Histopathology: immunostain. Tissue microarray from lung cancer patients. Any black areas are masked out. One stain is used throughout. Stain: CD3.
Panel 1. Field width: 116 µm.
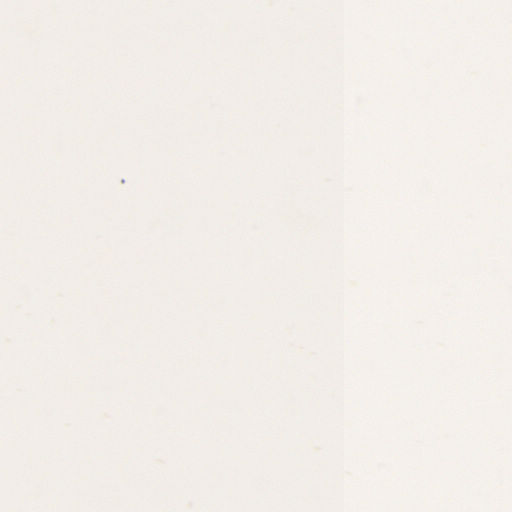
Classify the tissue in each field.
Background.
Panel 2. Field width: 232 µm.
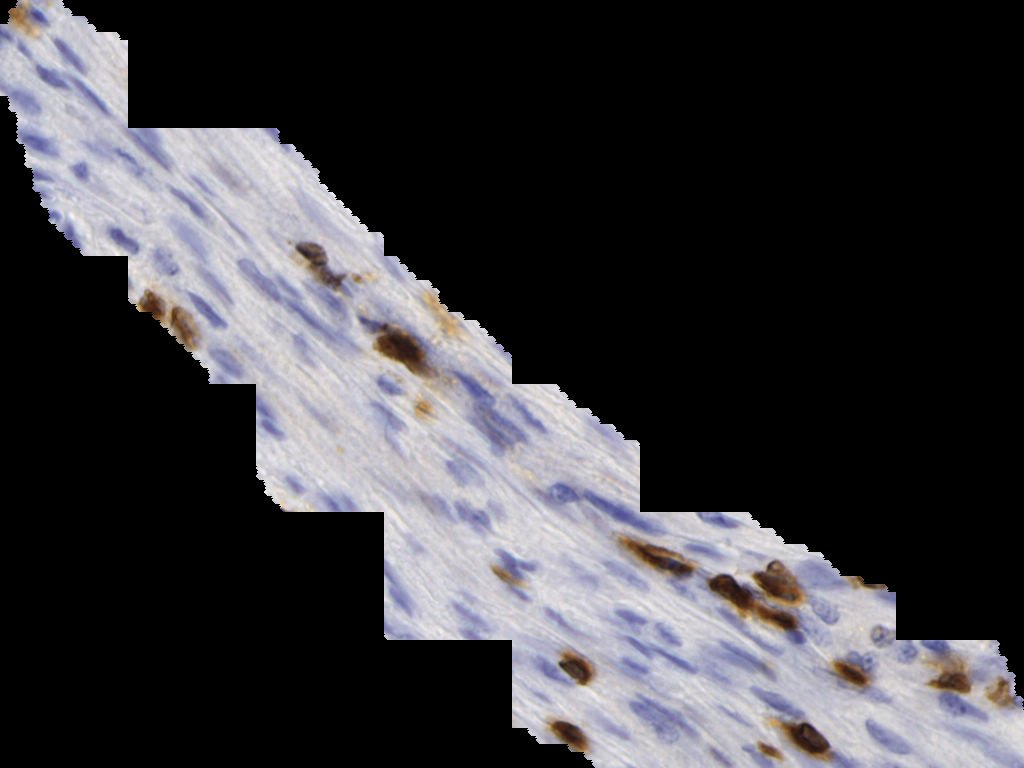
Stromal tissue.
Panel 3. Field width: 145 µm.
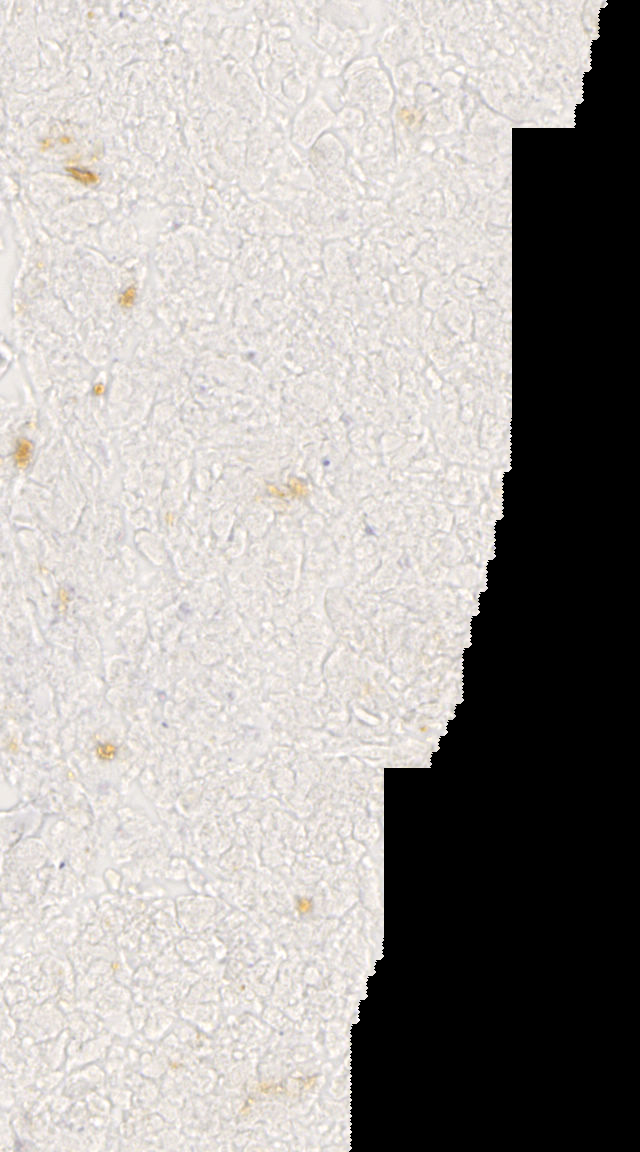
Necrotic tissue.